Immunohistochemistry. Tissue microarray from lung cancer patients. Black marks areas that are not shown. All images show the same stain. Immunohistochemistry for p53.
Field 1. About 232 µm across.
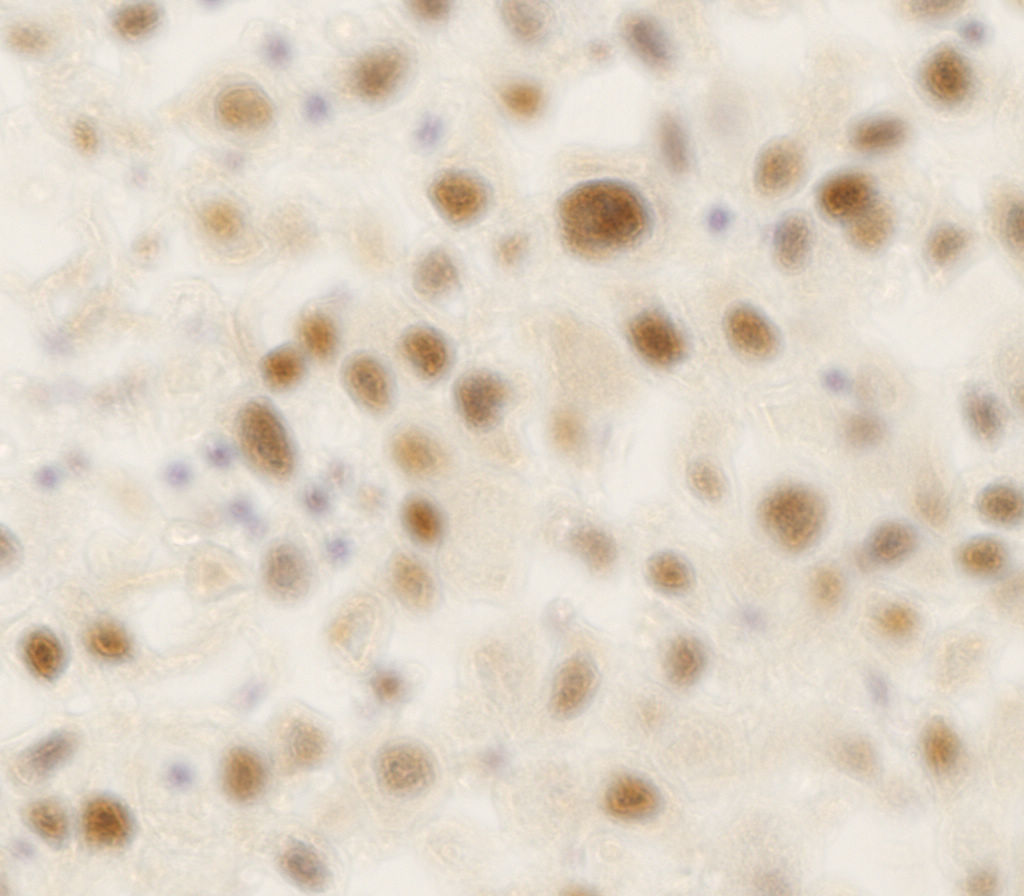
{"tissue": "tumor"}
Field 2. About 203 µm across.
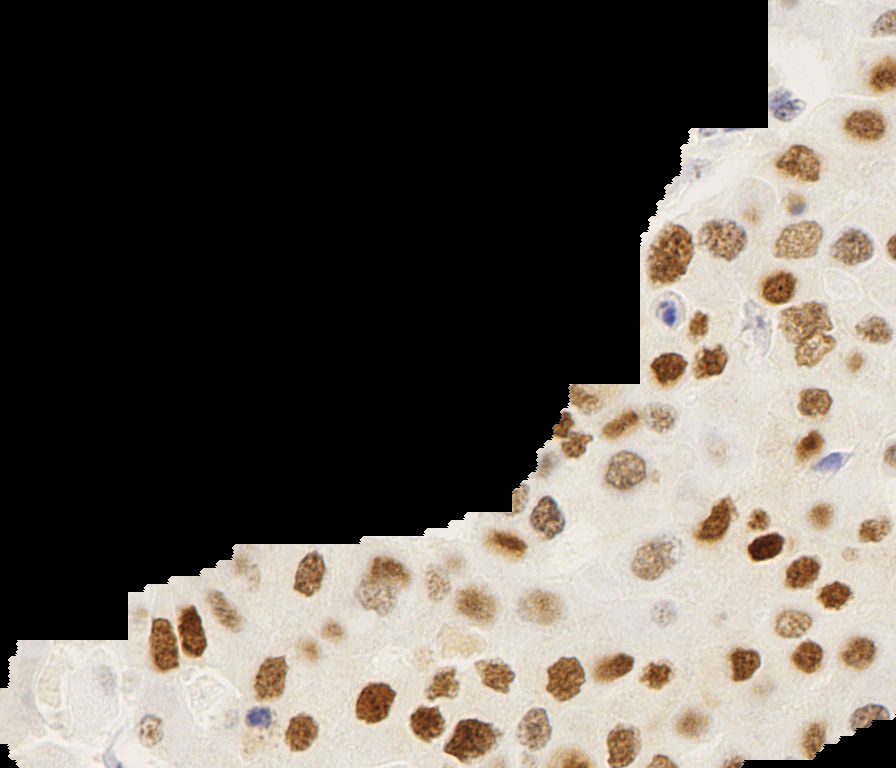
{"tissue": "tumor"}